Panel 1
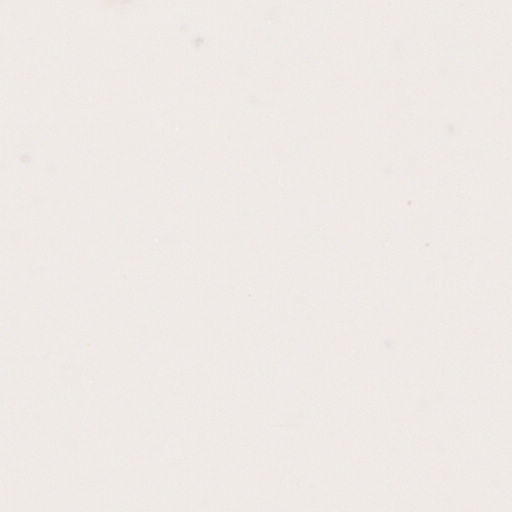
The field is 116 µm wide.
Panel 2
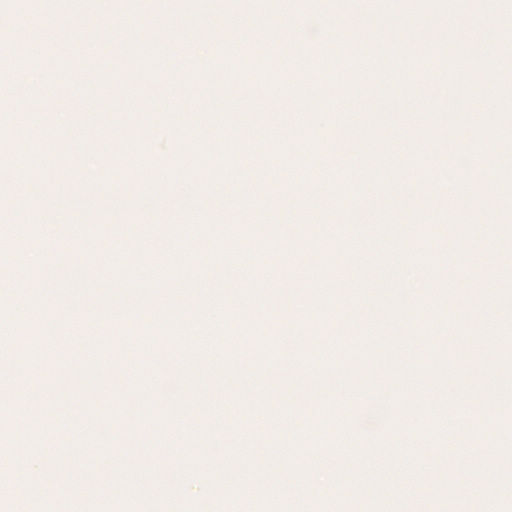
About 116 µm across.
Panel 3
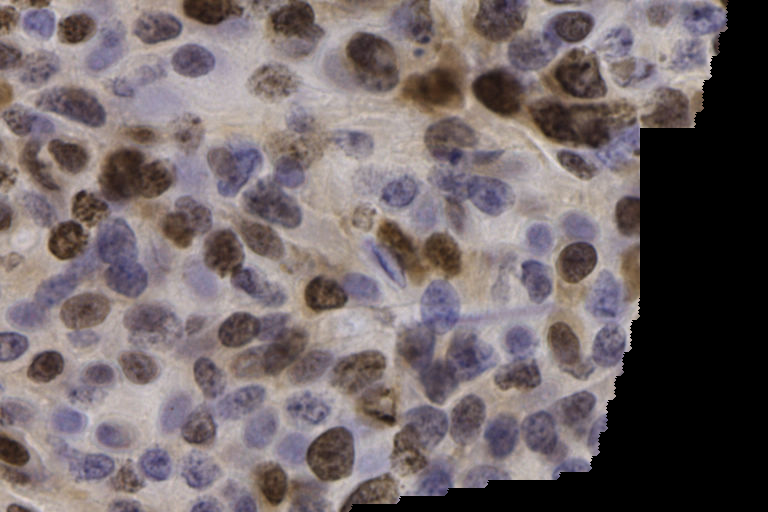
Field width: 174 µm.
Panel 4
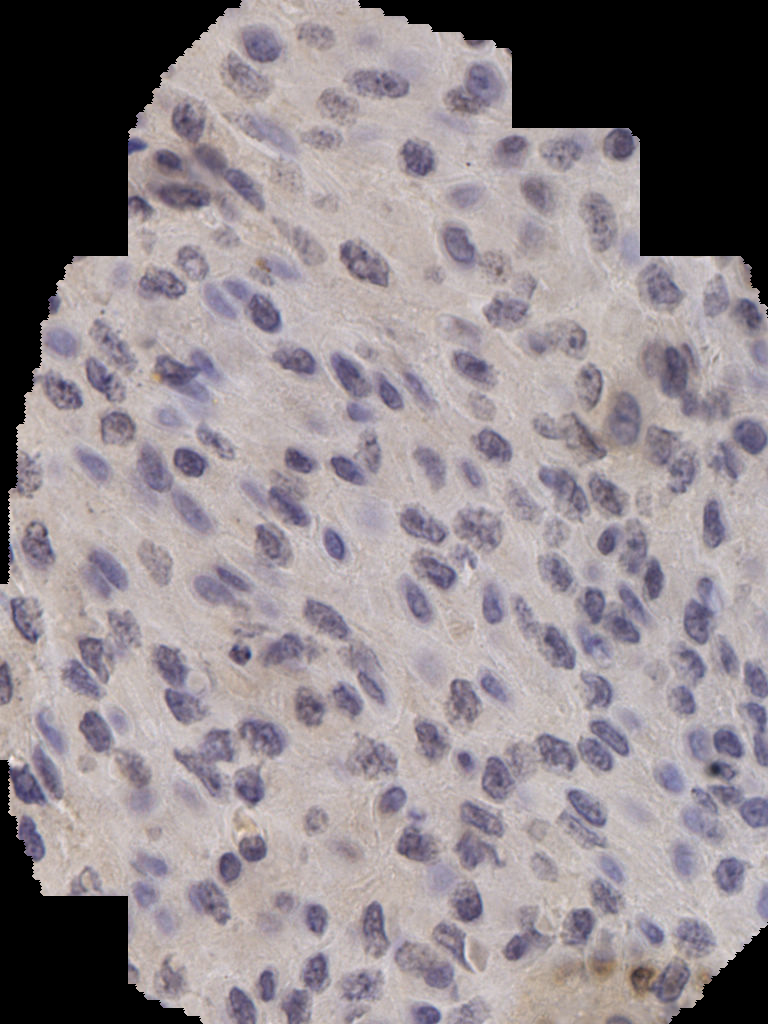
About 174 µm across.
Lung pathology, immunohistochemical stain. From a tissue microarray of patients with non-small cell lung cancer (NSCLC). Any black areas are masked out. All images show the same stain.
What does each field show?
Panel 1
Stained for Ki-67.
Background.
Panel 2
Background.
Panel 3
Tumor cells.
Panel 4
Tumor cells.